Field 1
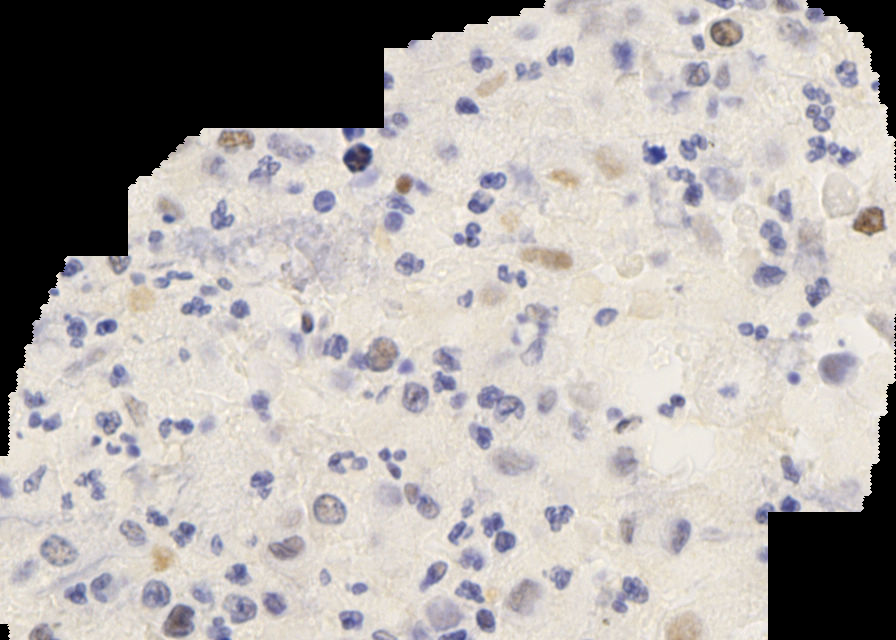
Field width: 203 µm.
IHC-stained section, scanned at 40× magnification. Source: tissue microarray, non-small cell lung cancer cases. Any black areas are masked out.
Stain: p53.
Predominantly stromal tissue.
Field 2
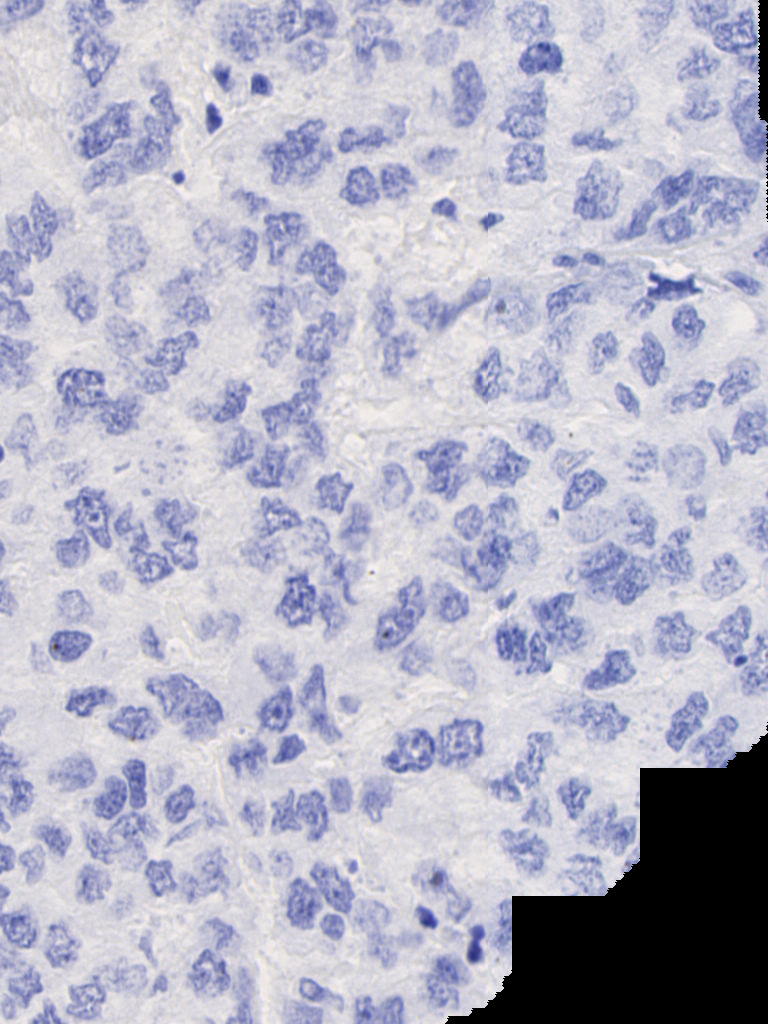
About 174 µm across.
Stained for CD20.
The region was marked as tumor cells.
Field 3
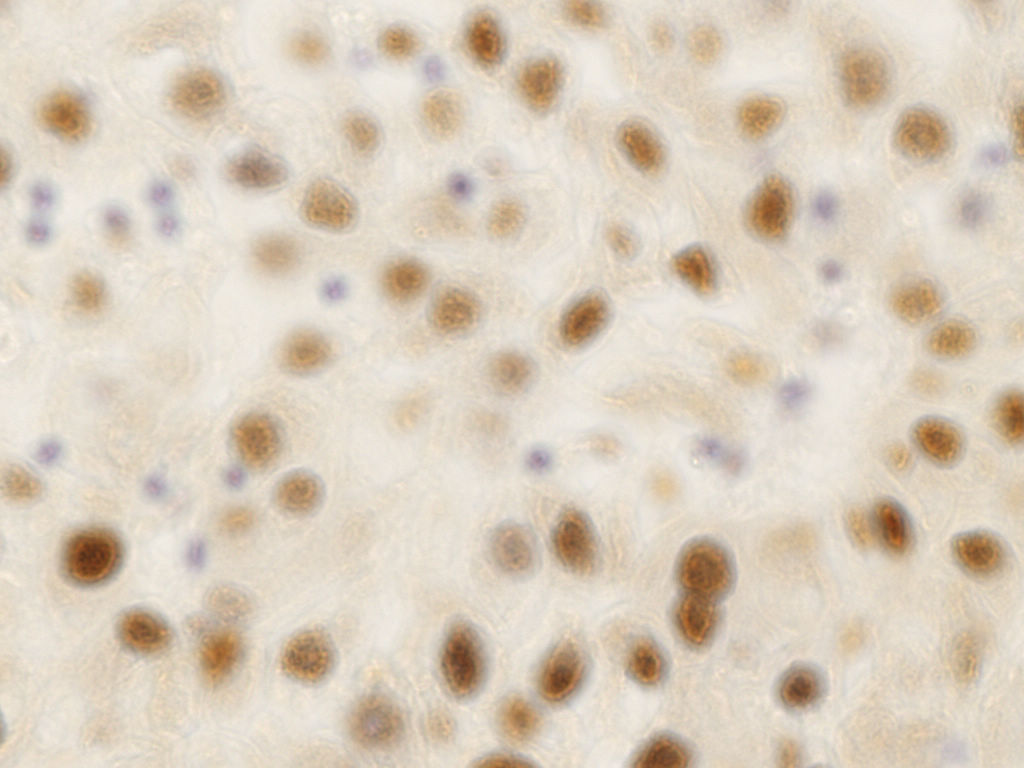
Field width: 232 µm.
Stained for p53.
Predominantly tumor cells.